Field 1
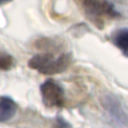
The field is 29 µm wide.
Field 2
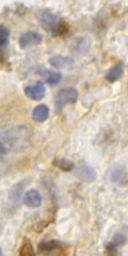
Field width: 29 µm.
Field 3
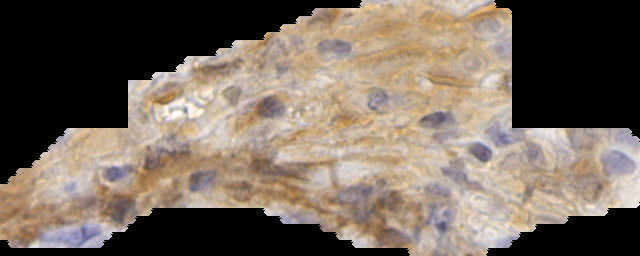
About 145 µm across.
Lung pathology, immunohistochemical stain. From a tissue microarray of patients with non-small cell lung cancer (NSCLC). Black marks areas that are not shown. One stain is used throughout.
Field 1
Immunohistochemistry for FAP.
Alveoli.
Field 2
This field shows alveoli.
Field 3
This field shows stroma.